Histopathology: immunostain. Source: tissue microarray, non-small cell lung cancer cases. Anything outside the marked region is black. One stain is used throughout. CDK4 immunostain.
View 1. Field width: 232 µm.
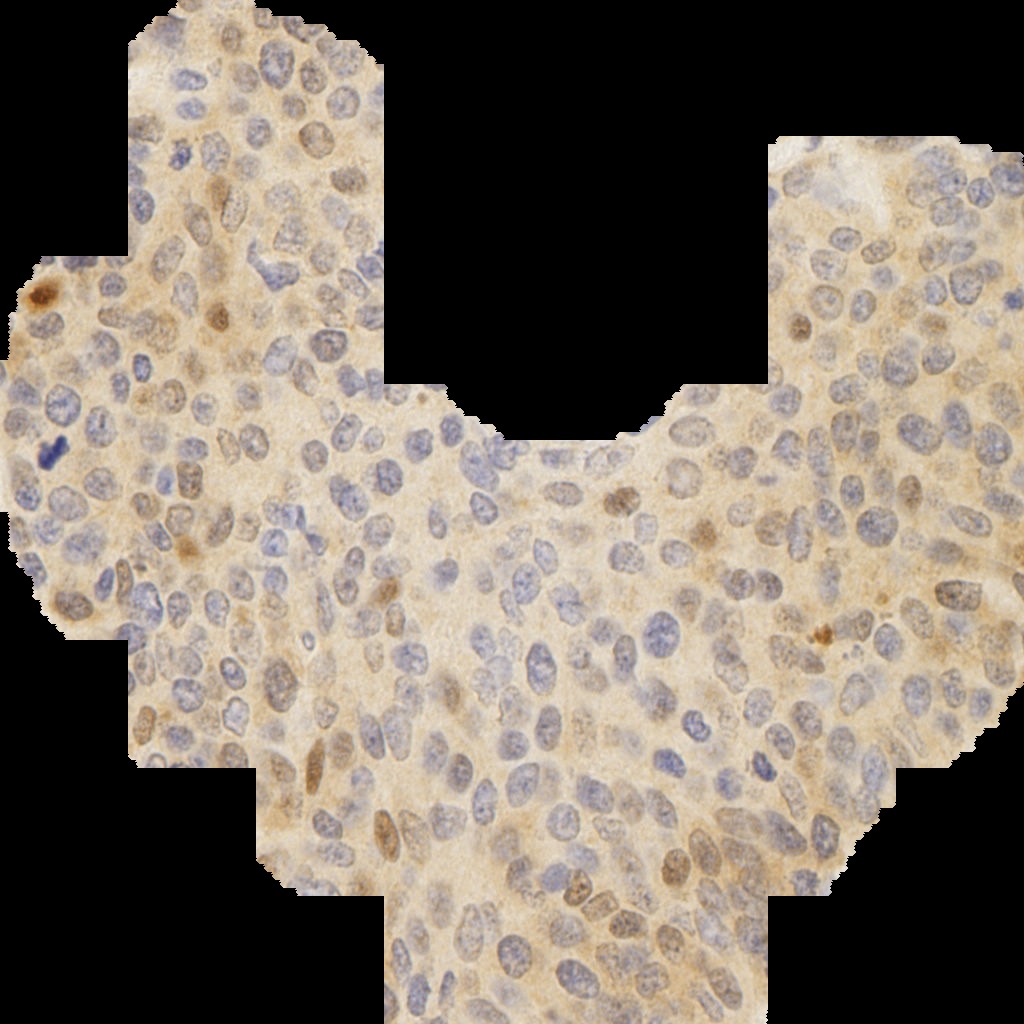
The field consists mainly of tumor.
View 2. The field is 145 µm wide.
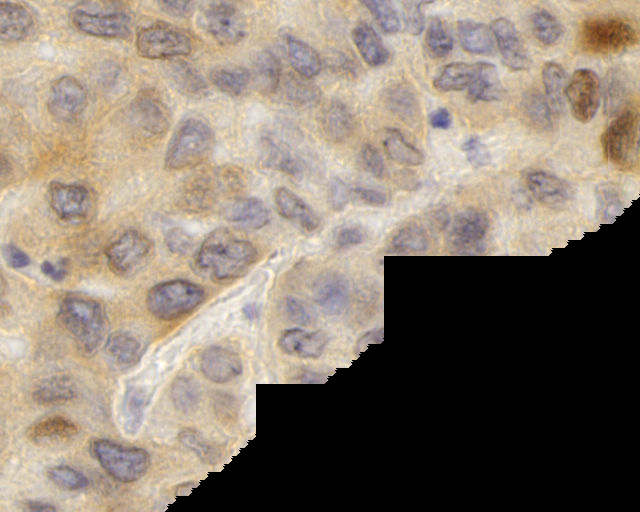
The region was marked as tumor.
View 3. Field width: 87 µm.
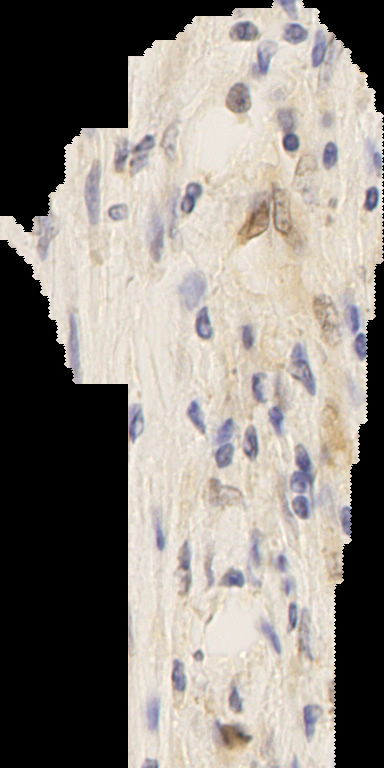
The region was marked as stromal tissue.